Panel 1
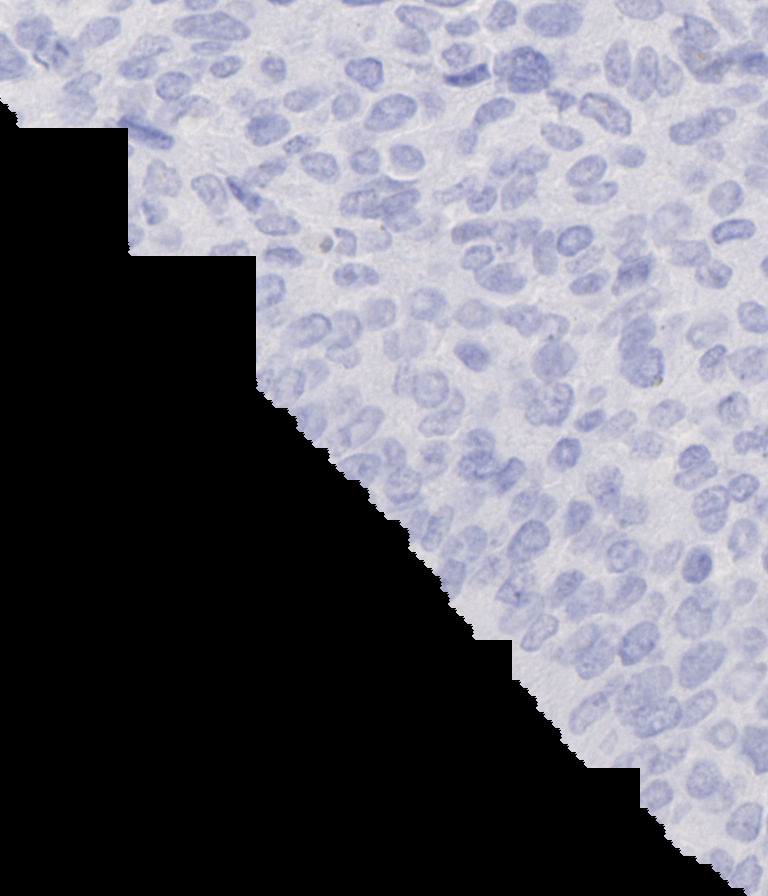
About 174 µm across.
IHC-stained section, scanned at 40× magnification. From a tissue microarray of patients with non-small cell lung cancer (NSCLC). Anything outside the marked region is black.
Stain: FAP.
The field consists mainly of tumor tissue.
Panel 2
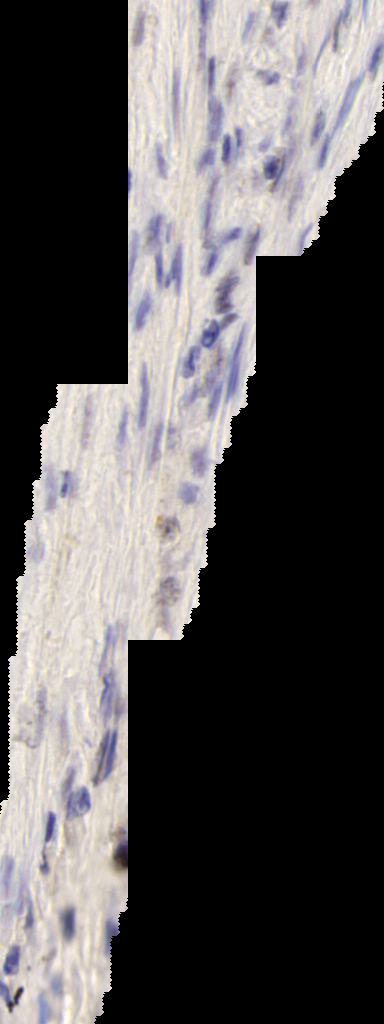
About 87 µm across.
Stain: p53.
Predominantly stroma.
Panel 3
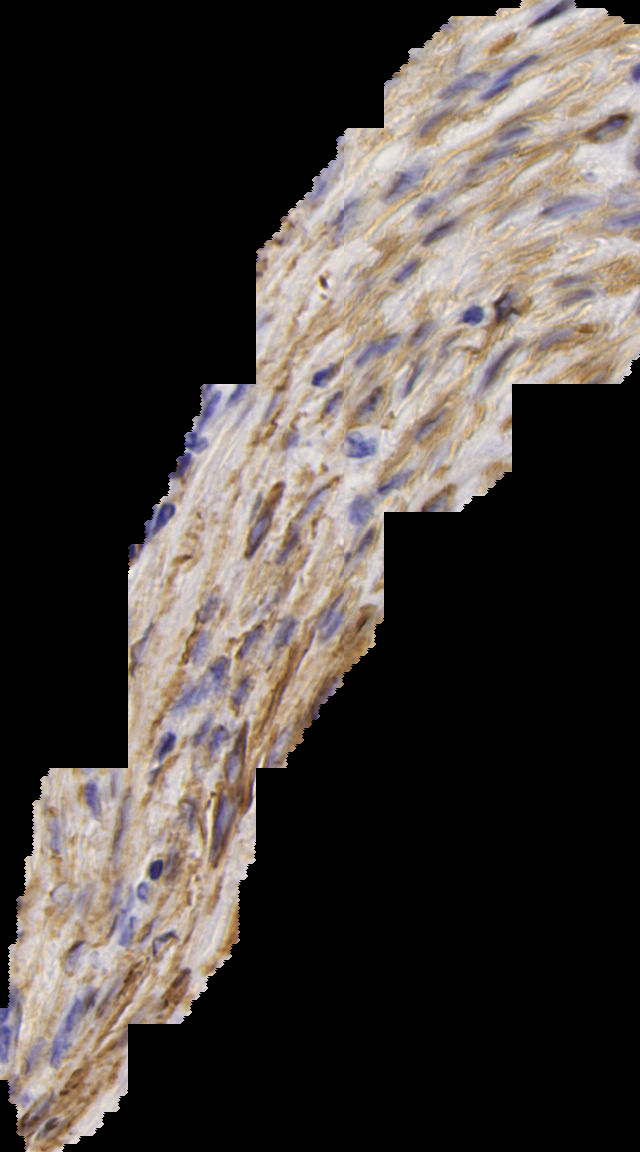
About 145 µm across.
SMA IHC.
Predominantly stroma.
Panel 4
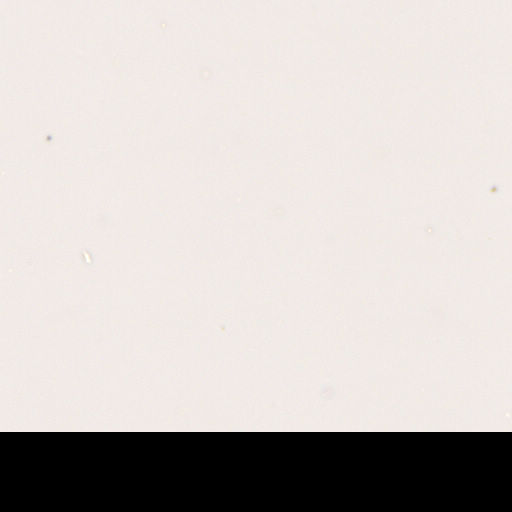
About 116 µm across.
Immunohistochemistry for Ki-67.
Labeled "background".
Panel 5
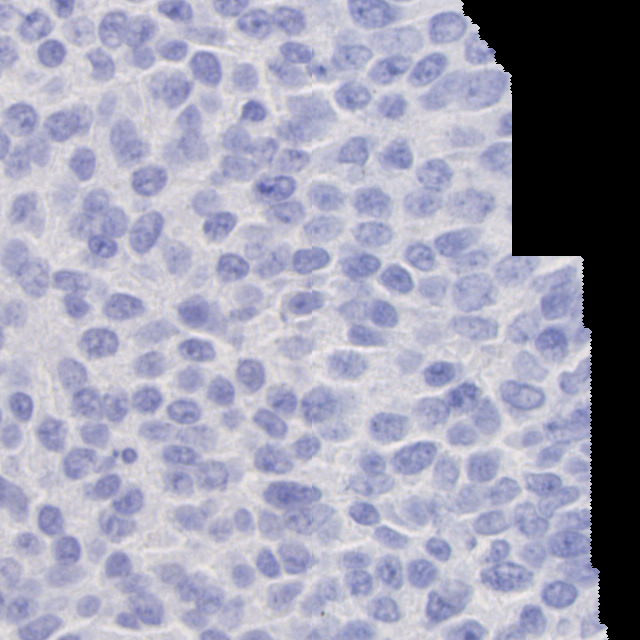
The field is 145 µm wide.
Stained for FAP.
This field shows tumor tissue.